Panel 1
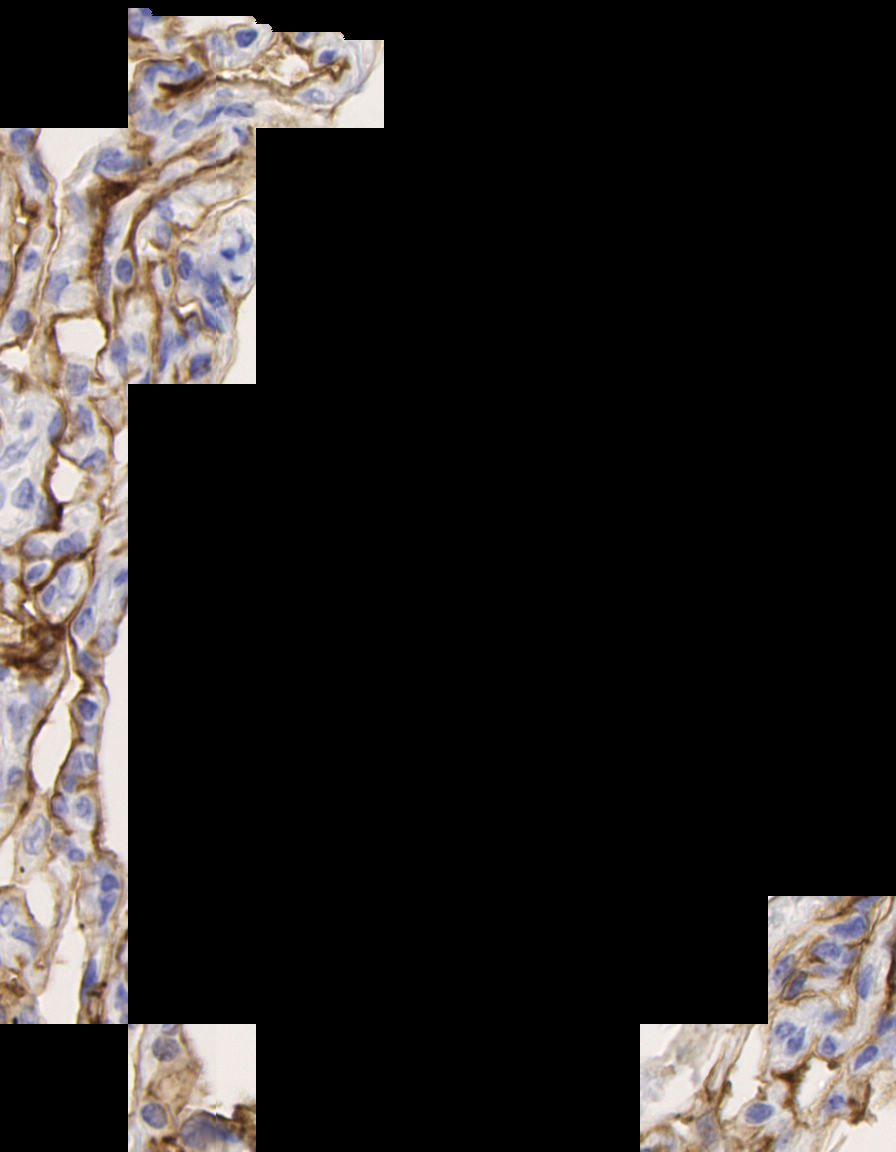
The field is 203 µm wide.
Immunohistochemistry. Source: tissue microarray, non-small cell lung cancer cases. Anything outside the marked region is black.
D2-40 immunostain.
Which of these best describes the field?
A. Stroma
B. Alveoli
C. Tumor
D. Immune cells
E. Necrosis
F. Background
B. Alveoli
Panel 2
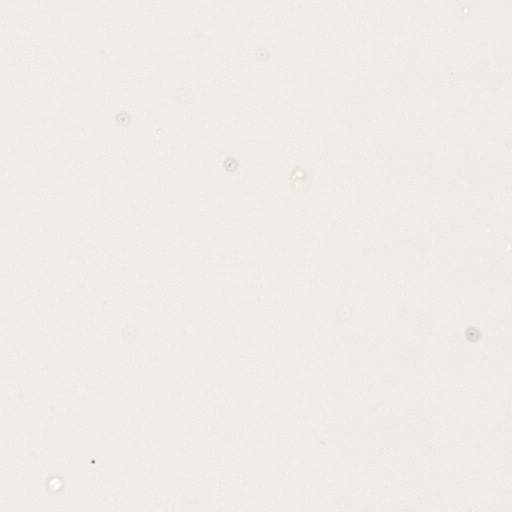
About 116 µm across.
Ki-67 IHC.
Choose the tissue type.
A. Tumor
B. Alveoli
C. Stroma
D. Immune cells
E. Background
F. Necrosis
E. Background